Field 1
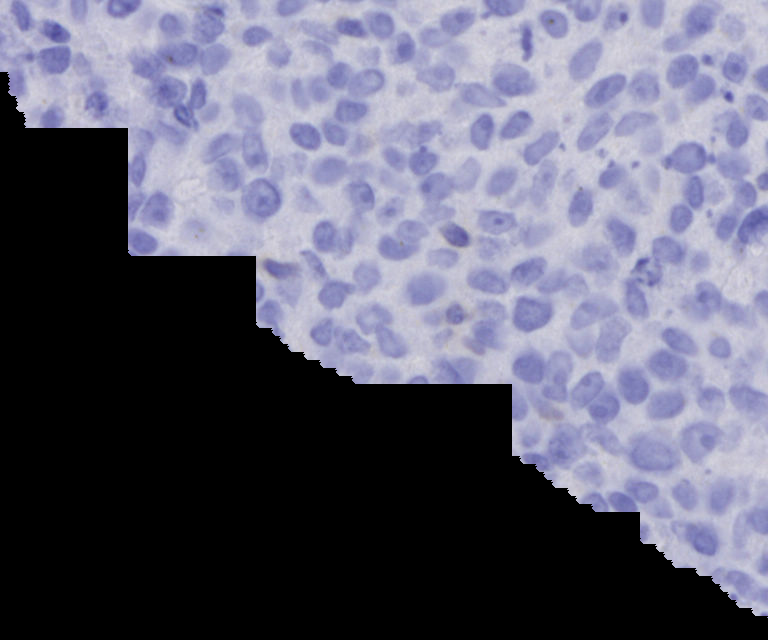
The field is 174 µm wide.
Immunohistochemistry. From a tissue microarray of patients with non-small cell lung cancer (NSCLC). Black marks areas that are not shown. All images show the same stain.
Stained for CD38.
{"tissue": "tumor"}
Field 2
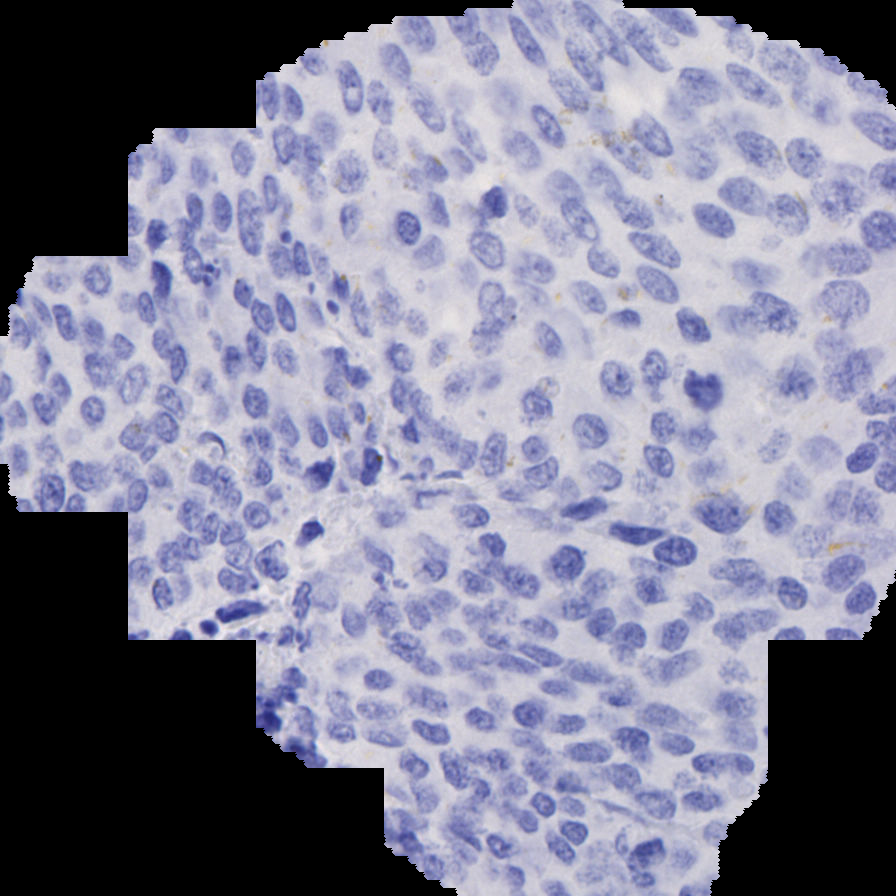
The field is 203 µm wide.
{"tissue": "tumor"}